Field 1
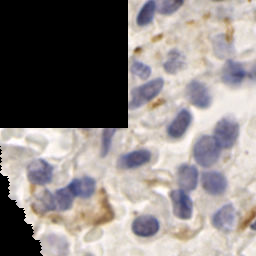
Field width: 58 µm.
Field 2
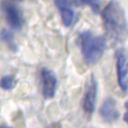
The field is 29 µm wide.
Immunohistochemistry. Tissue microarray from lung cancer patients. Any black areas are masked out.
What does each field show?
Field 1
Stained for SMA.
Alveoli.
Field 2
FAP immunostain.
Alveoli.